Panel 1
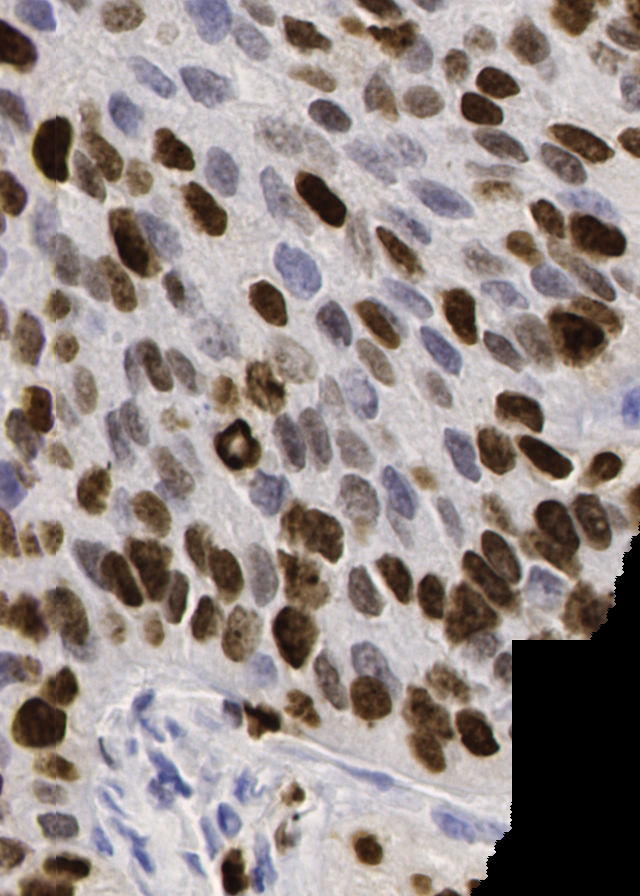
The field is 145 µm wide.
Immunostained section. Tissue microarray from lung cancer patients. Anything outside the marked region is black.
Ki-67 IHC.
{"tissue": "tumor"}
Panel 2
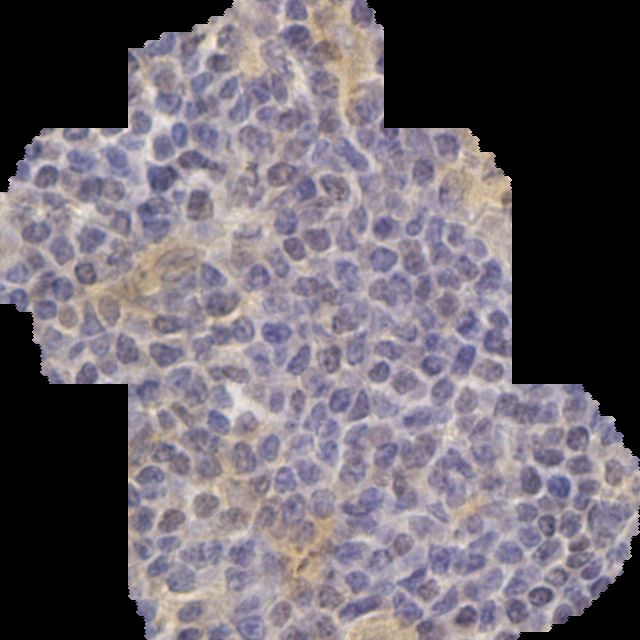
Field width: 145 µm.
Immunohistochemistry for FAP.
{"tissue": "immune cells"}
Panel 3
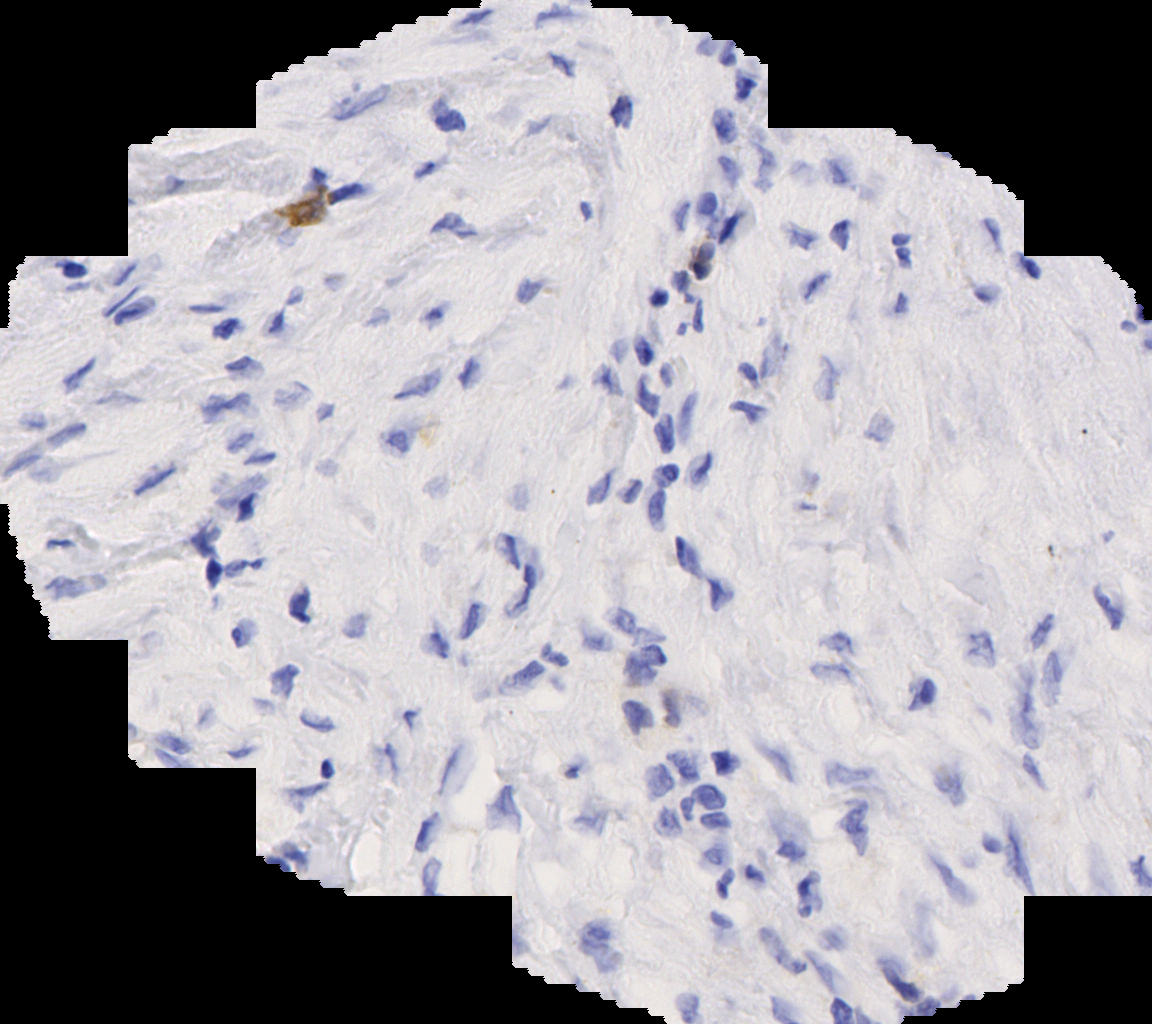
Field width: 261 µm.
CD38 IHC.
{"tissue": "stroma"}